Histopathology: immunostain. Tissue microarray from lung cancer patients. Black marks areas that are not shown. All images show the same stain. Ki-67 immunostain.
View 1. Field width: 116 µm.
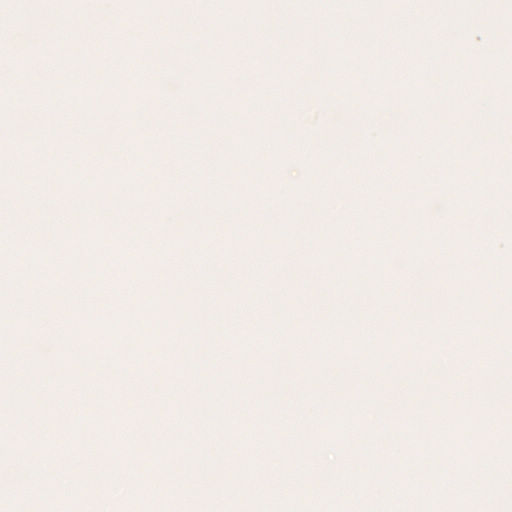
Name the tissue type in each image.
Background.
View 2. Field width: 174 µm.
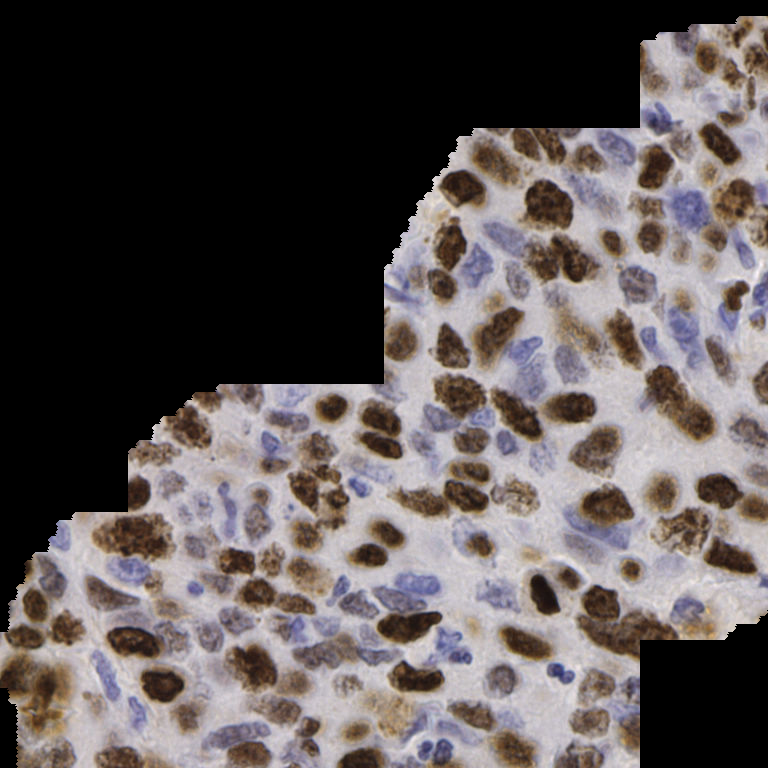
Tumor tissue.